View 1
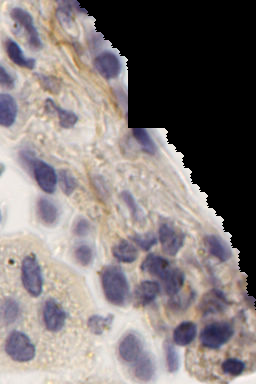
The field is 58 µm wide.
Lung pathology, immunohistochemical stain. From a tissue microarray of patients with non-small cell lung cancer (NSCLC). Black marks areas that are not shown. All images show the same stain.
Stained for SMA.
Tissue type: alveolar tissue.
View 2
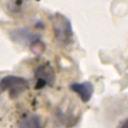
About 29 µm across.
The field consists mainly of alveolar tissue.